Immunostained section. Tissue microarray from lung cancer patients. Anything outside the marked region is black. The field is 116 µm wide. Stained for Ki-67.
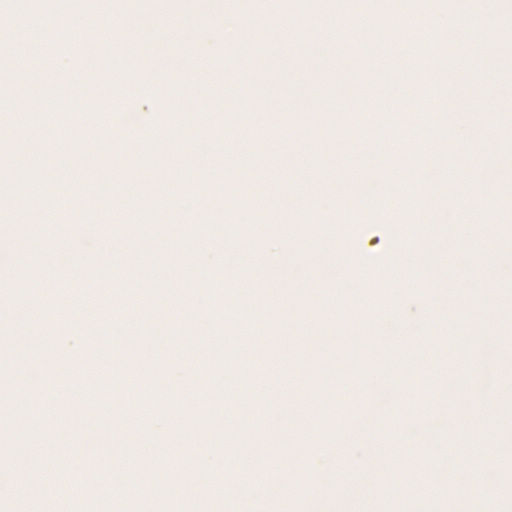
Tissue: background